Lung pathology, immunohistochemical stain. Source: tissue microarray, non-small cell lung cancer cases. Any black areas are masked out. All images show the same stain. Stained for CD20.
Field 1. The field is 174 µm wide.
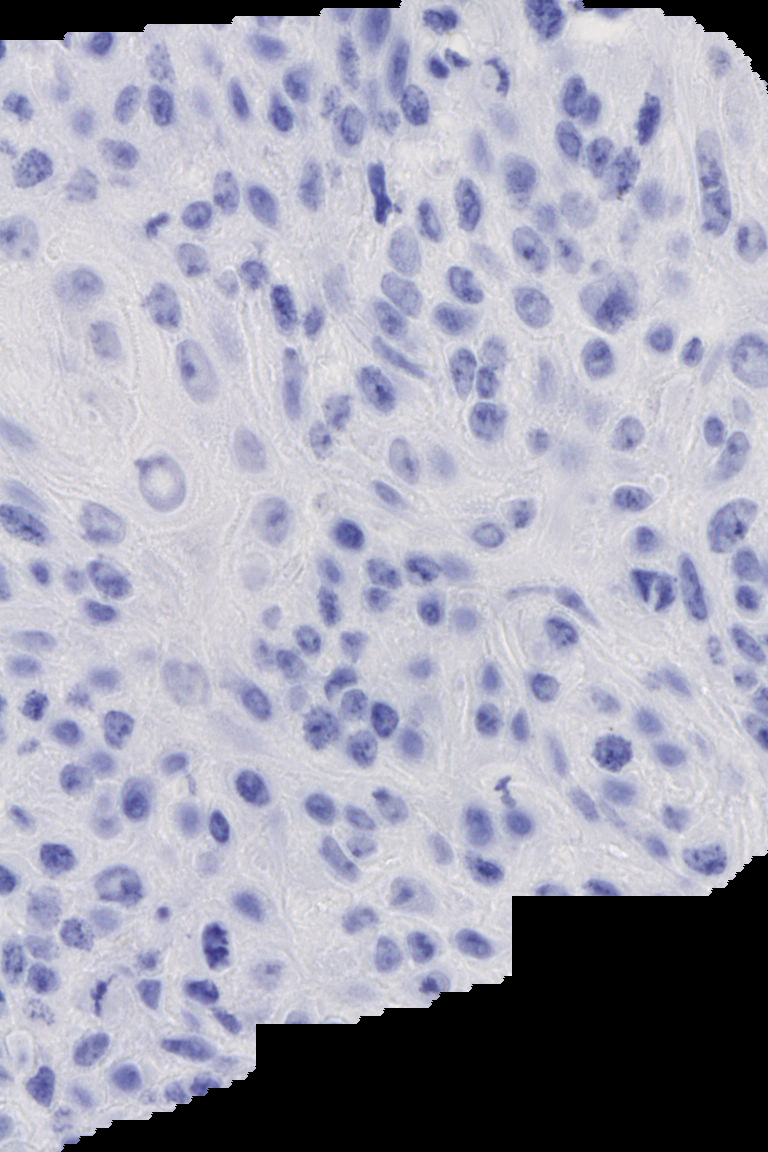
The field consists mainly of tumor.
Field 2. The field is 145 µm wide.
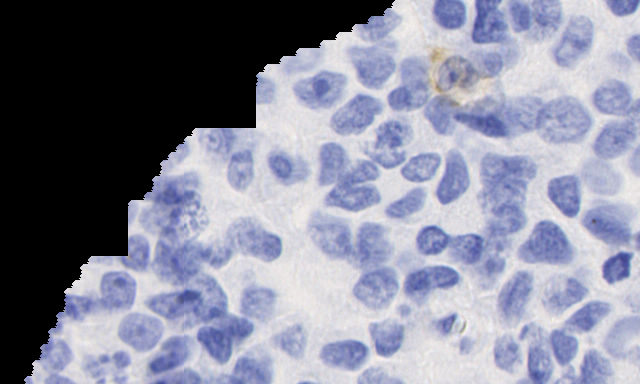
The field consists mainly of tumor.